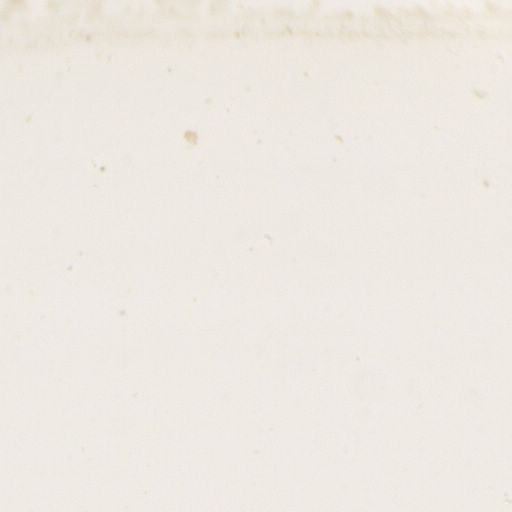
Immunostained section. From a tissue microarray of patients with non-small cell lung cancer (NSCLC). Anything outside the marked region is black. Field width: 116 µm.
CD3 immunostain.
Tissue type: background.